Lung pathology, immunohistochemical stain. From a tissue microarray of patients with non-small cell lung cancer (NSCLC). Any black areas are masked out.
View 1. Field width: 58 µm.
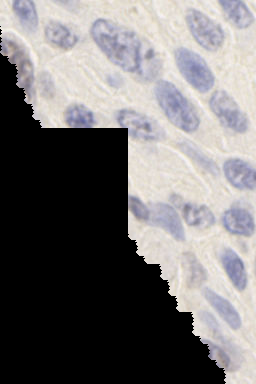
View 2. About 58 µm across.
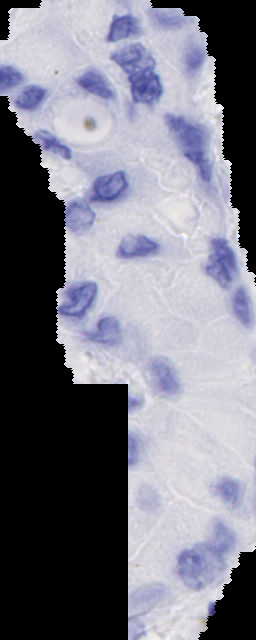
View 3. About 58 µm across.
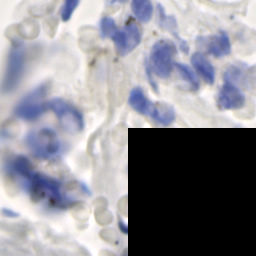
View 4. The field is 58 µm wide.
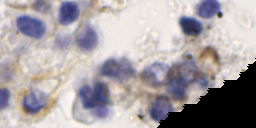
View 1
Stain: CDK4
Tissue: tumor
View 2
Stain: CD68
Tissue: tumor
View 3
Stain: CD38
Tissue: alveoli
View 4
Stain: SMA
Tissue: alveoli